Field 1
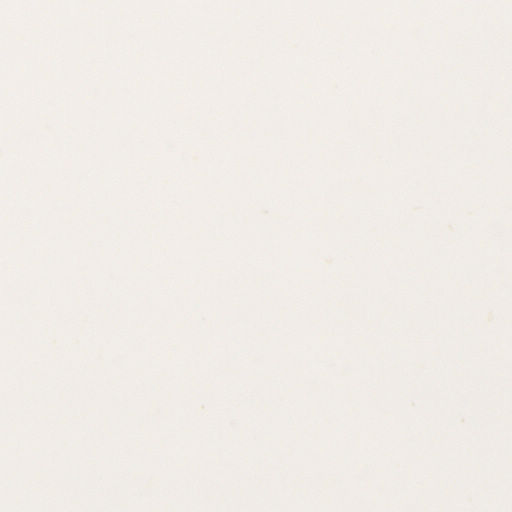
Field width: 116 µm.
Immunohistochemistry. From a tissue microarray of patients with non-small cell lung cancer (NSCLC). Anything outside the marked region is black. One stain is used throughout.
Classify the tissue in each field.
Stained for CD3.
Background.
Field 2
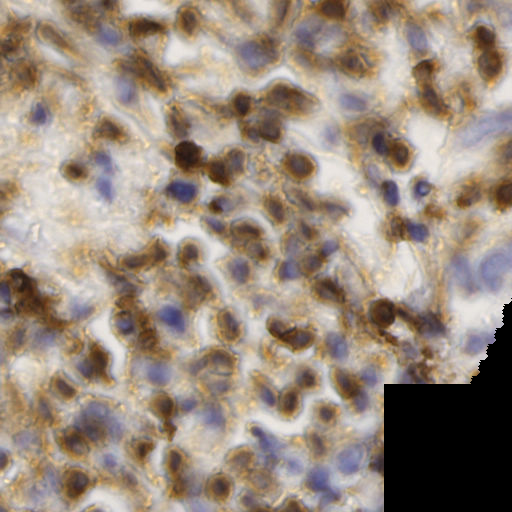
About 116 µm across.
Immune cells.
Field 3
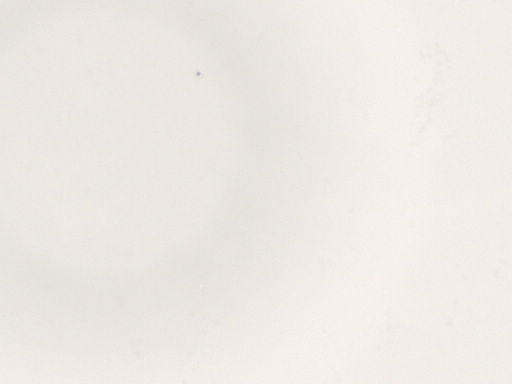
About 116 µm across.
Background.